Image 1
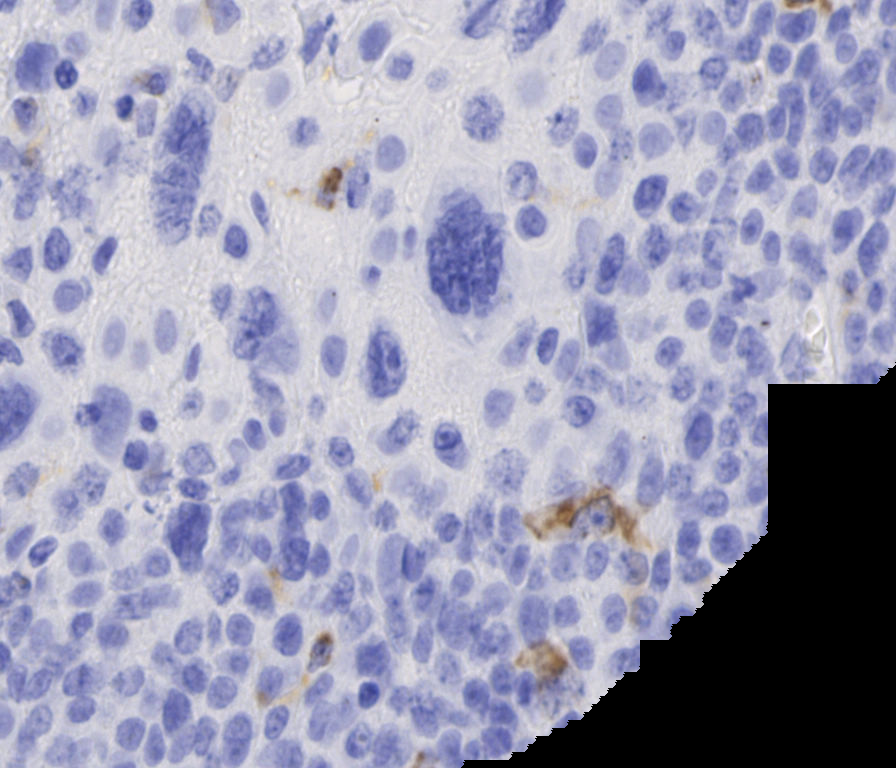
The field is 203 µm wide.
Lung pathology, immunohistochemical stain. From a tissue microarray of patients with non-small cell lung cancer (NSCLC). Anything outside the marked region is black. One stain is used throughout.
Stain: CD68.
This field shows tumor.
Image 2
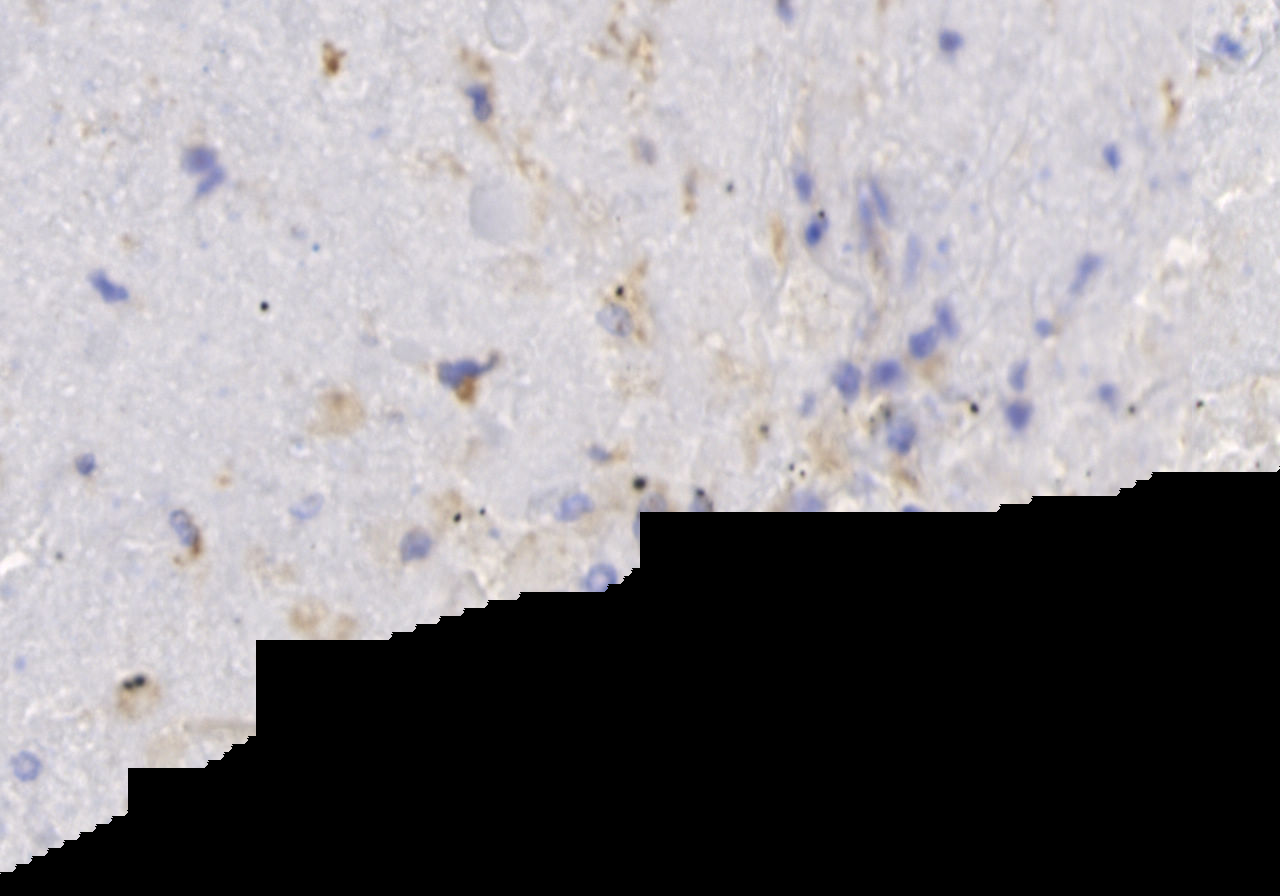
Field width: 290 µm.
The region was marked as necrotic tissue.